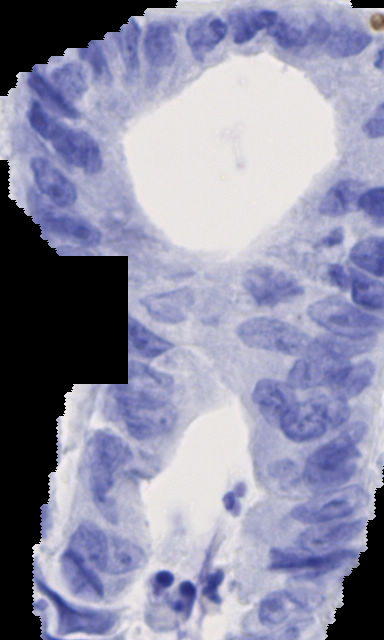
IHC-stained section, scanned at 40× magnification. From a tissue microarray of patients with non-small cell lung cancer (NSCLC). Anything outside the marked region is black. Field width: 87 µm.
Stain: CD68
Tissue: tumor